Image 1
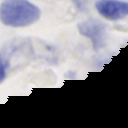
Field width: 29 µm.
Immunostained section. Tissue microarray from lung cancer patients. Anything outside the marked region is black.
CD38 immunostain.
Predominantly alveoli.
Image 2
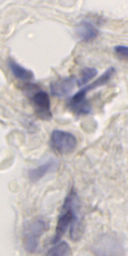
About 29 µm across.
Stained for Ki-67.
Tissue type: alveoli.
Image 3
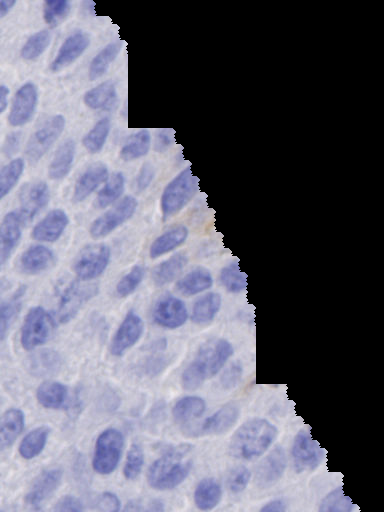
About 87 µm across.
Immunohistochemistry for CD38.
Tissue type: tumor tissue.
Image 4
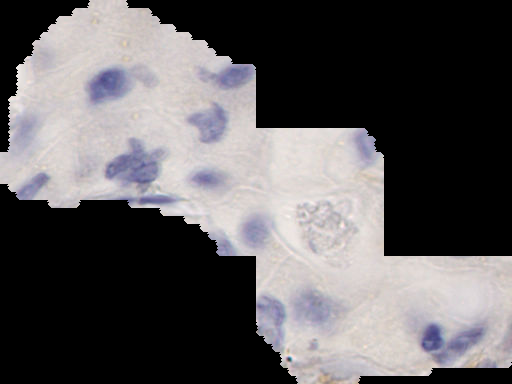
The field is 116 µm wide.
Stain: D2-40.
Tissue type: tumor tissue.